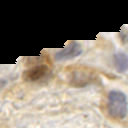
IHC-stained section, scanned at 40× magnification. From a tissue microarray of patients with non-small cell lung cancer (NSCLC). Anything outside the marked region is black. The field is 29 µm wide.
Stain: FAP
Tissue: alveoli